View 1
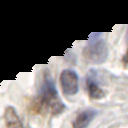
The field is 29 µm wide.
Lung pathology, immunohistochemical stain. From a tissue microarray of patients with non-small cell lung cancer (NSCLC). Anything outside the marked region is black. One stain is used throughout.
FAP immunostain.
The region was marked as alveoli.
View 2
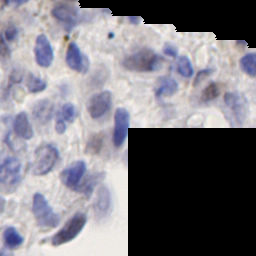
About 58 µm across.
The field consists mainly of alveoli.